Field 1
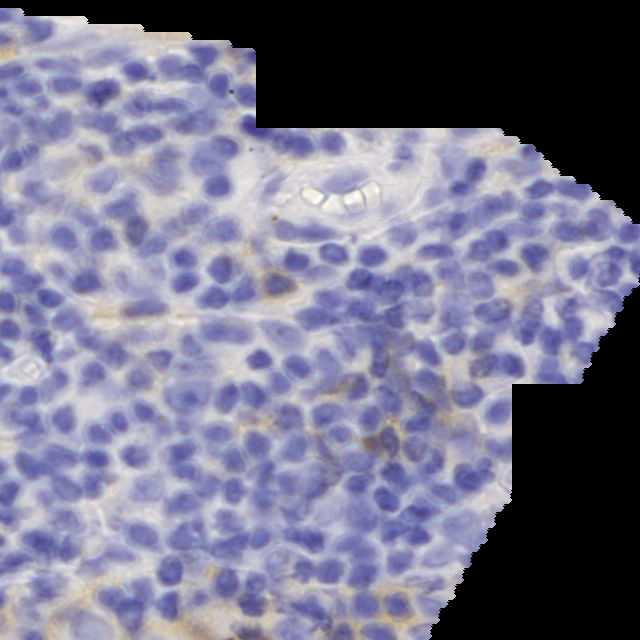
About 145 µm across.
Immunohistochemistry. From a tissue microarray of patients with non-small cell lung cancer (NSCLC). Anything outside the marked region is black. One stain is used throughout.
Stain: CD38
Tissue: immune cells
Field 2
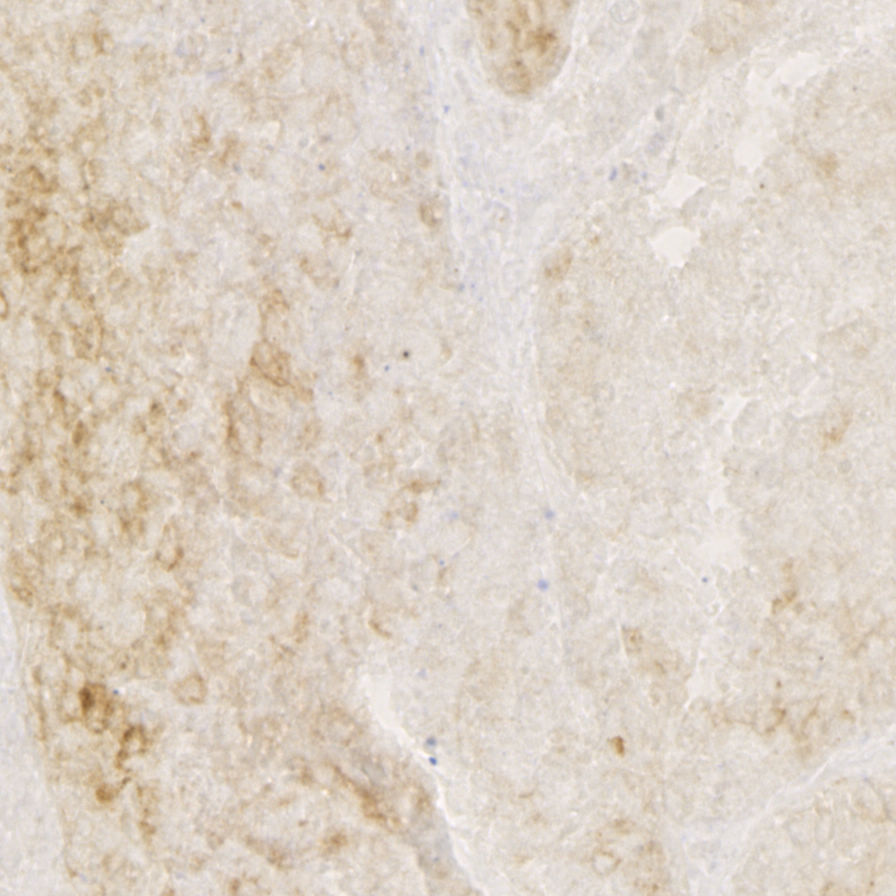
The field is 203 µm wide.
Tissue: necrosis
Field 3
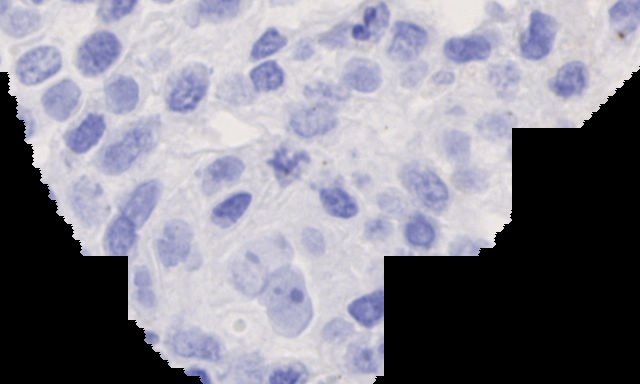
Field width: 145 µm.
Tissue: tumor